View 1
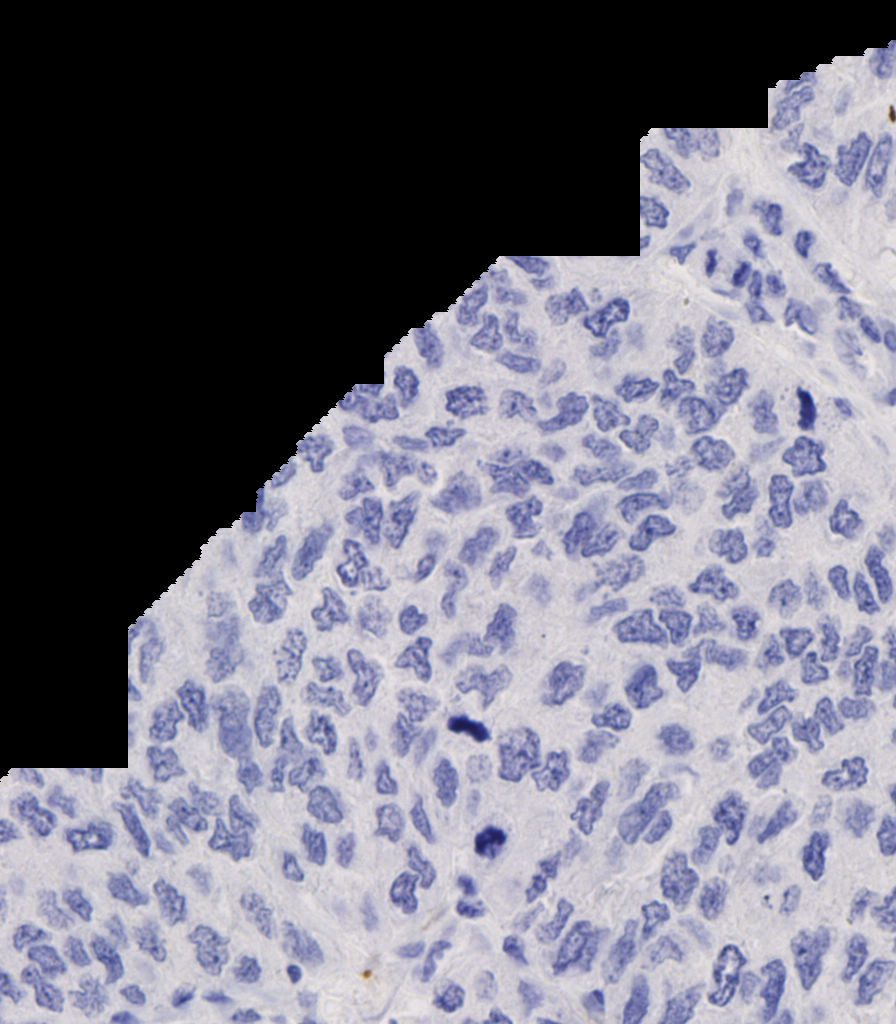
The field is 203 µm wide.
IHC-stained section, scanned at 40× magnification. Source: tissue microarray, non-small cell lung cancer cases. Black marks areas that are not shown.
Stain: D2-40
Tissue: tumor
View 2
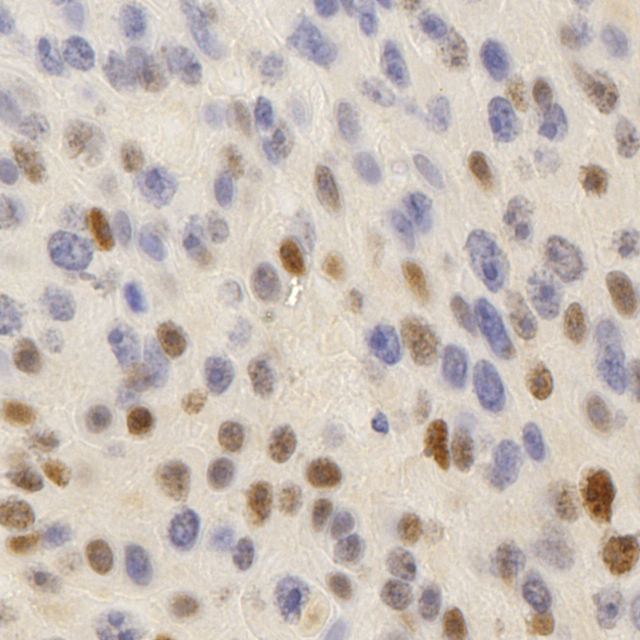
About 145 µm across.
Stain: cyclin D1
Tissue: tumor
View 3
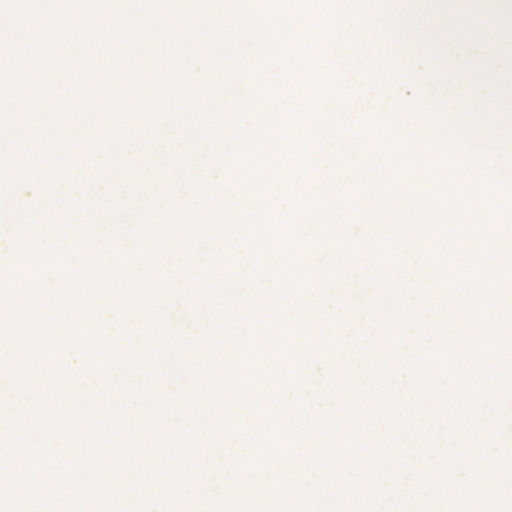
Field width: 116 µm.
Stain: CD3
Tissue: background